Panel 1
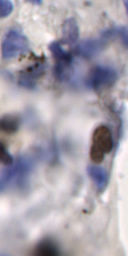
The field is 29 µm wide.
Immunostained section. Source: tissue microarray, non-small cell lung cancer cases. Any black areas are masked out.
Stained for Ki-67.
{"tissue": "alveoli"}
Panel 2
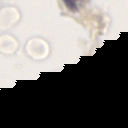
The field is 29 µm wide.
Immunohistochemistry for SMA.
{"tissue": "alveoli"}
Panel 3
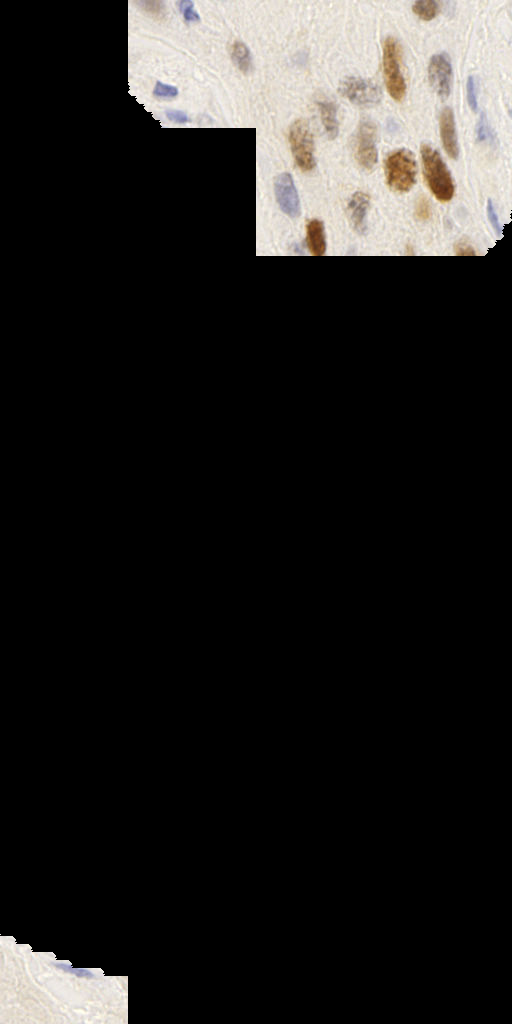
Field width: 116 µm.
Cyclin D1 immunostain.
{"tissue": "tumor"}